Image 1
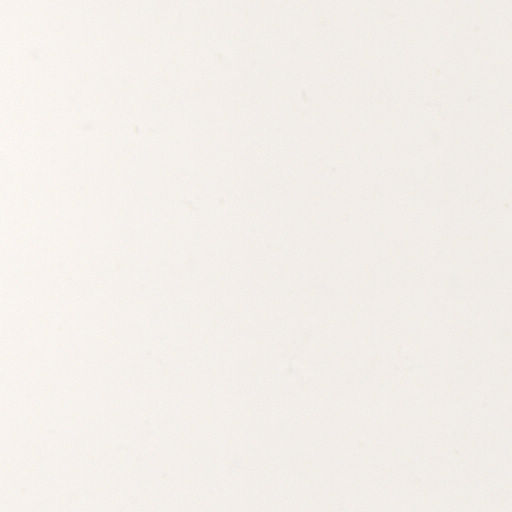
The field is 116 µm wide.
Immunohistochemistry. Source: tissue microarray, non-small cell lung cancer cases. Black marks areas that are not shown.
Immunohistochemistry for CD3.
{"tissue": "background"}
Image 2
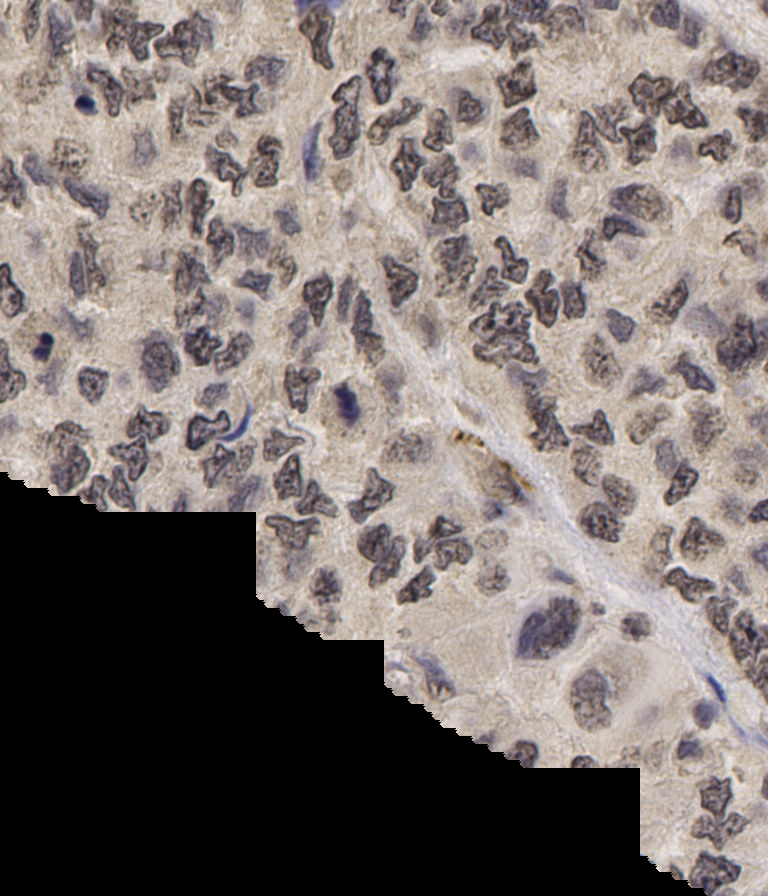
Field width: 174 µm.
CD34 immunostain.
{"tissue": "tumor"}